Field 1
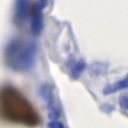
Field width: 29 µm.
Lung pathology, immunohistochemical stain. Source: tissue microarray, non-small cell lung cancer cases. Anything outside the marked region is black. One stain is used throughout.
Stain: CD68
Tissue: alveoli
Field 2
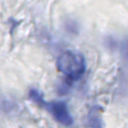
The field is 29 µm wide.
Tissue: alveoli